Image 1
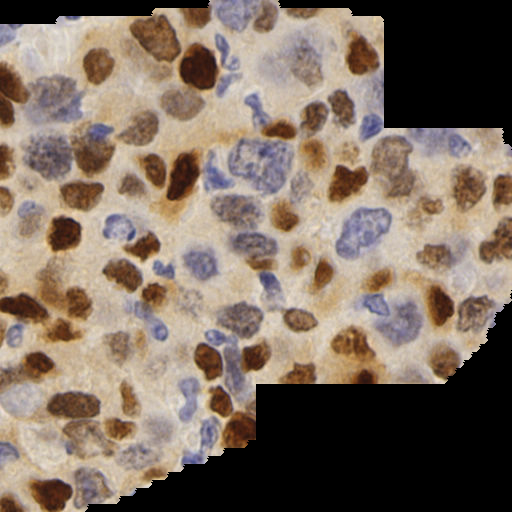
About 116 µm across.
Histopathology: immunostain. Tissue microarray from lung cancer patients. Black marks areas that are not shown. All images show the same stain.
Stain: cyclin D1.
Predominantly tumor cells.
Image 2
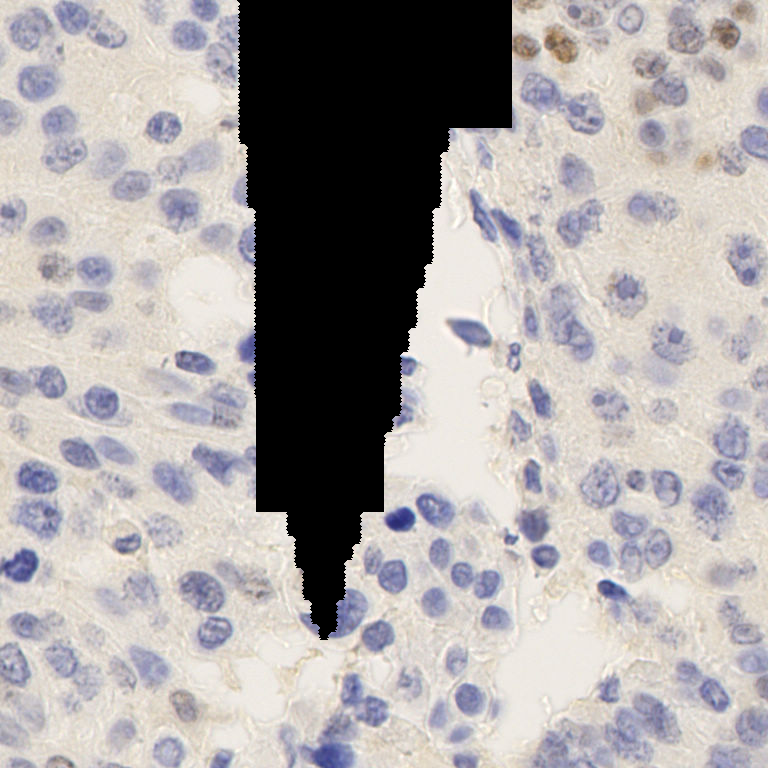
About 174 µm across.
The field consists mainly of tumor cells.